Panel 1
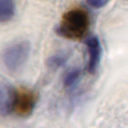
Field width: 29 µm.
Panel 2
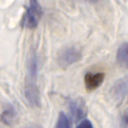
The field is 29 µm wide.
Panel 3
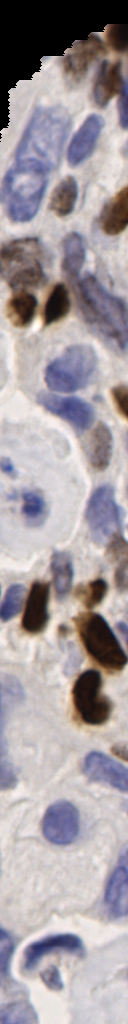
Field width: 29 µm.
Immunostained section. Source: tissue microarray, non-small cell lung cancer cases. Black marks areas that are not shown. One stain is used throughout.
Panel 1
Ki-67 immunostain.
{"tissue": "alveoli"}
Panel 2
{"tissue": "alveoli"}
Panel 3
{"tissue": "tumor"}